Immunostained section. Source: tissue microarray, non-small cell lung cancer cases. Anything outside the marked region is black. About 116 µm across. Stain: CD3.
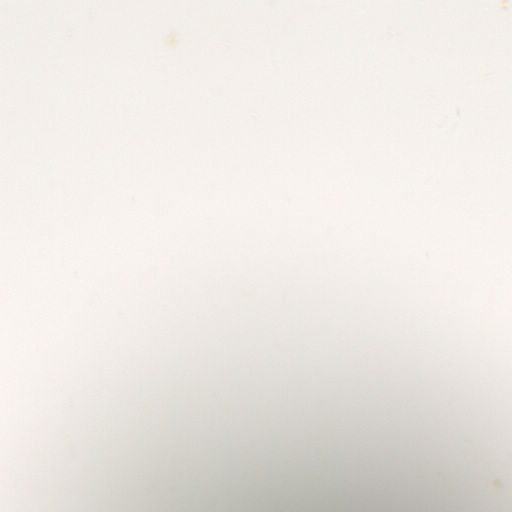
Tissue: background